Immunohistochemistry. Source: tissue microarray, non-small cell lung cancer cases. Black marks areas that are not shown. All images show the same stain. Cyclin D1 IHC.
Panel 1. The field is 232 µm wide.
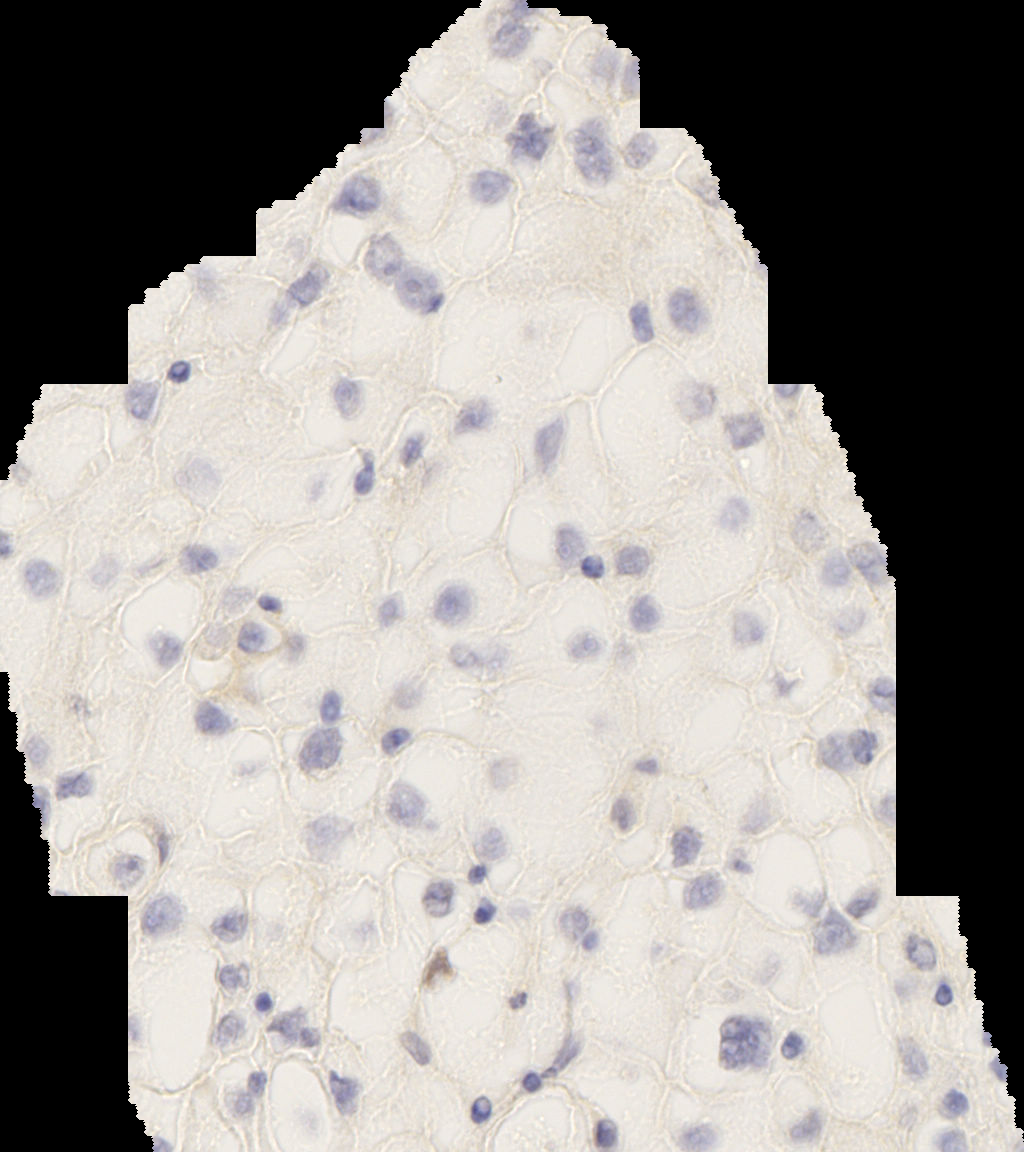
Tissue: tumor
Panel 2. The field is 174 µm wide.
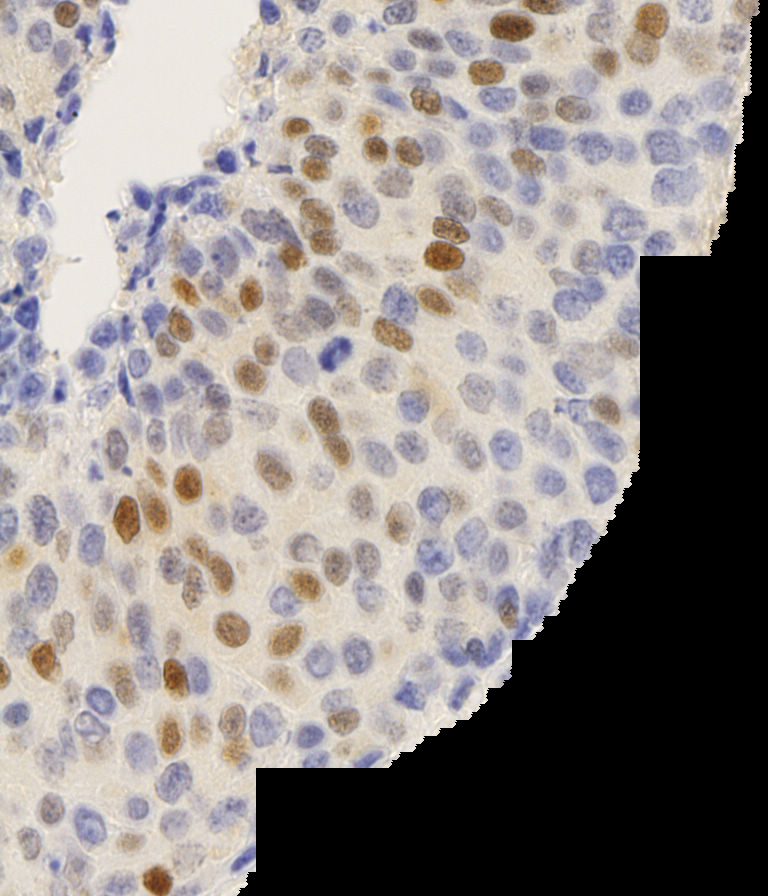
Tissue: tumor